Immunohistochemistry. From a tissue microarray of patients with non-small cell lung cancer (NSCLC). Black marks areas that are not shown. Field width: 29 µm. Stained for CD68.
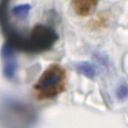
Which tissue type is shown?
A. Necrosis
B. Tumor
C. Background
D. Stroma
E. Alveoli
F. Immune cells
E. Alveoli